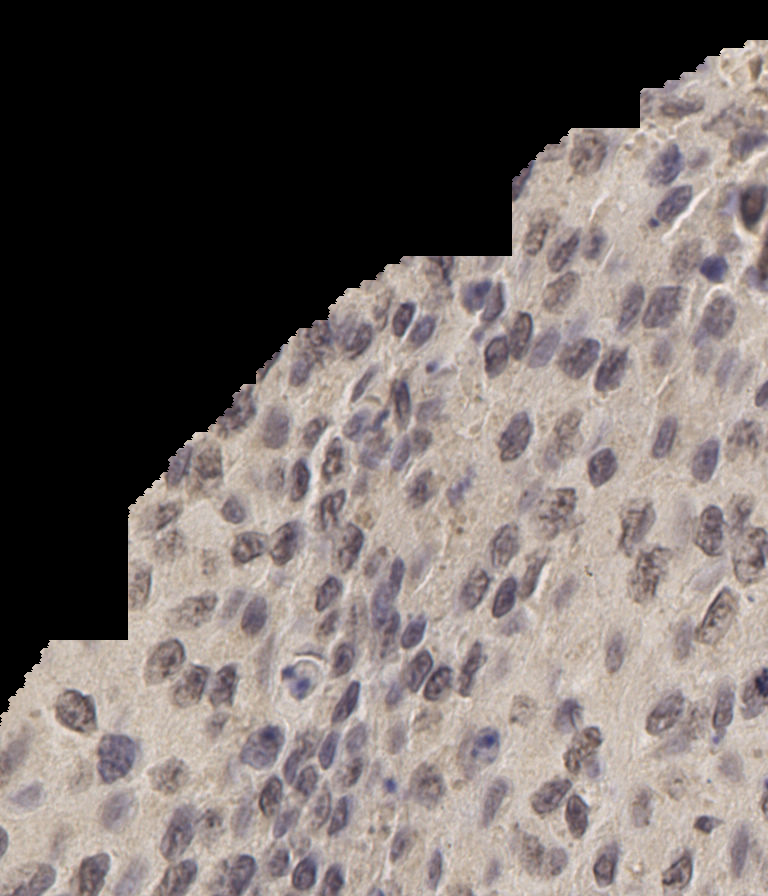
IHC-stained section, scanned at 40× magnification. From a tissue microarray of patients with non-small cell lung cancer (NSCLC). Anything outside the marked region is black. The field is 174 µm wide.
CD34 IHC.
The field consists mainly of tumor cells.